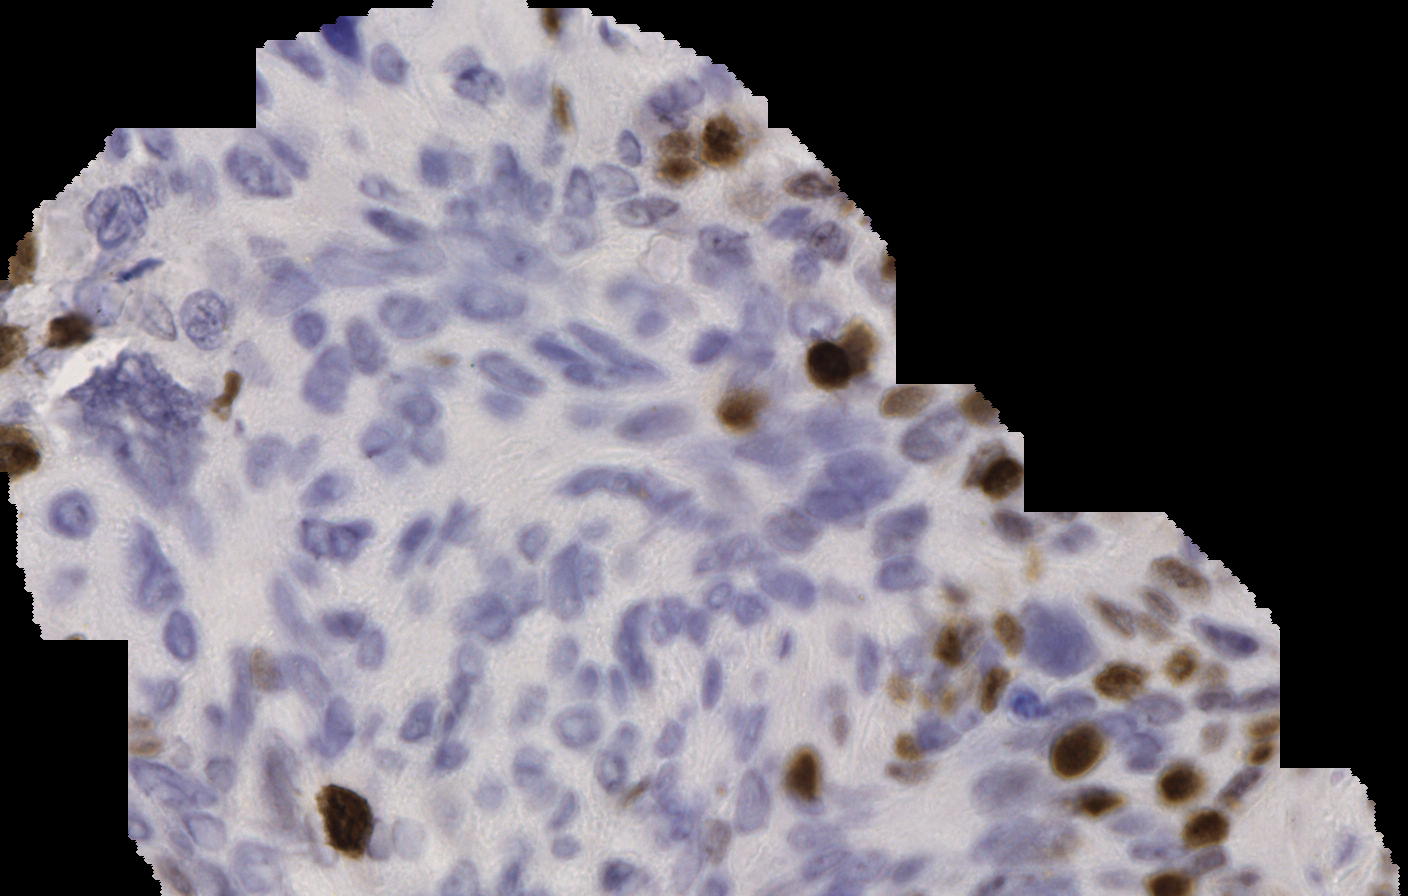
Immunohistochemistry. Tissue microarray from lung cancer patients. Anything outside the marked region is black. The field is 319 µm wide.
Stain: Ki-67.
The field consists mainly of tumor cells.